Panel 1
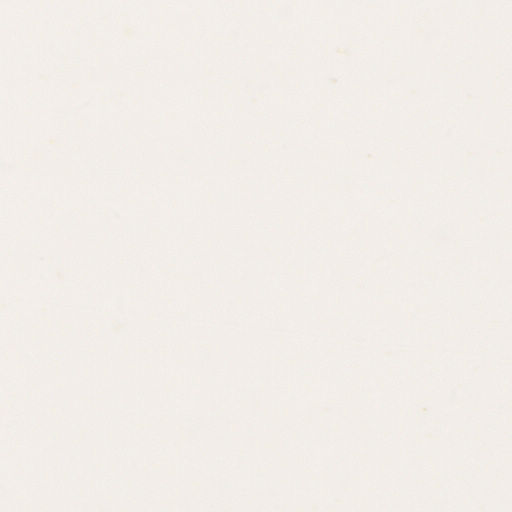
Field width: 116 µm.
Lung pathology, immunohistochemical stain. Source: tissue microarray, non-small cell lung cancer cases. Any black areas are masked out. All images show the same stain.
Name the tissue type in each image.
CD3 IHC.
Background.
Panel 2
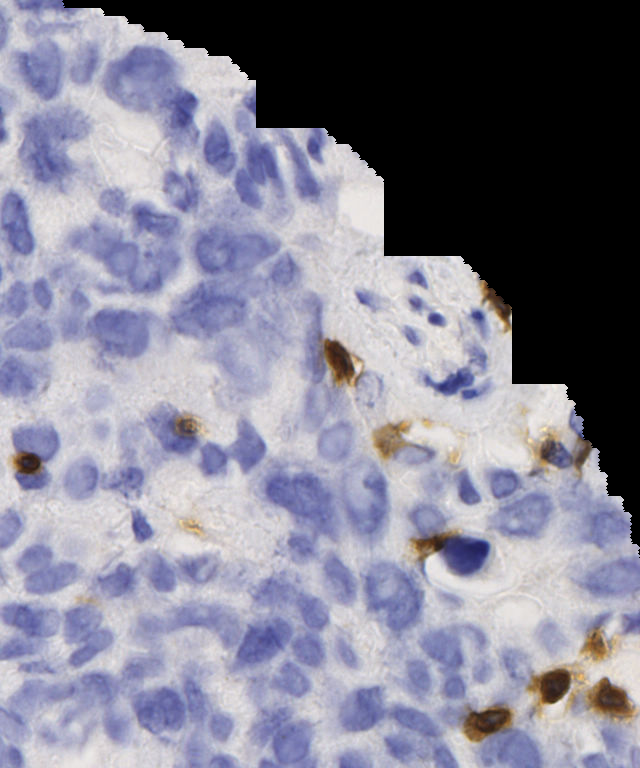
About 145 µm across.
Tumor tissue.